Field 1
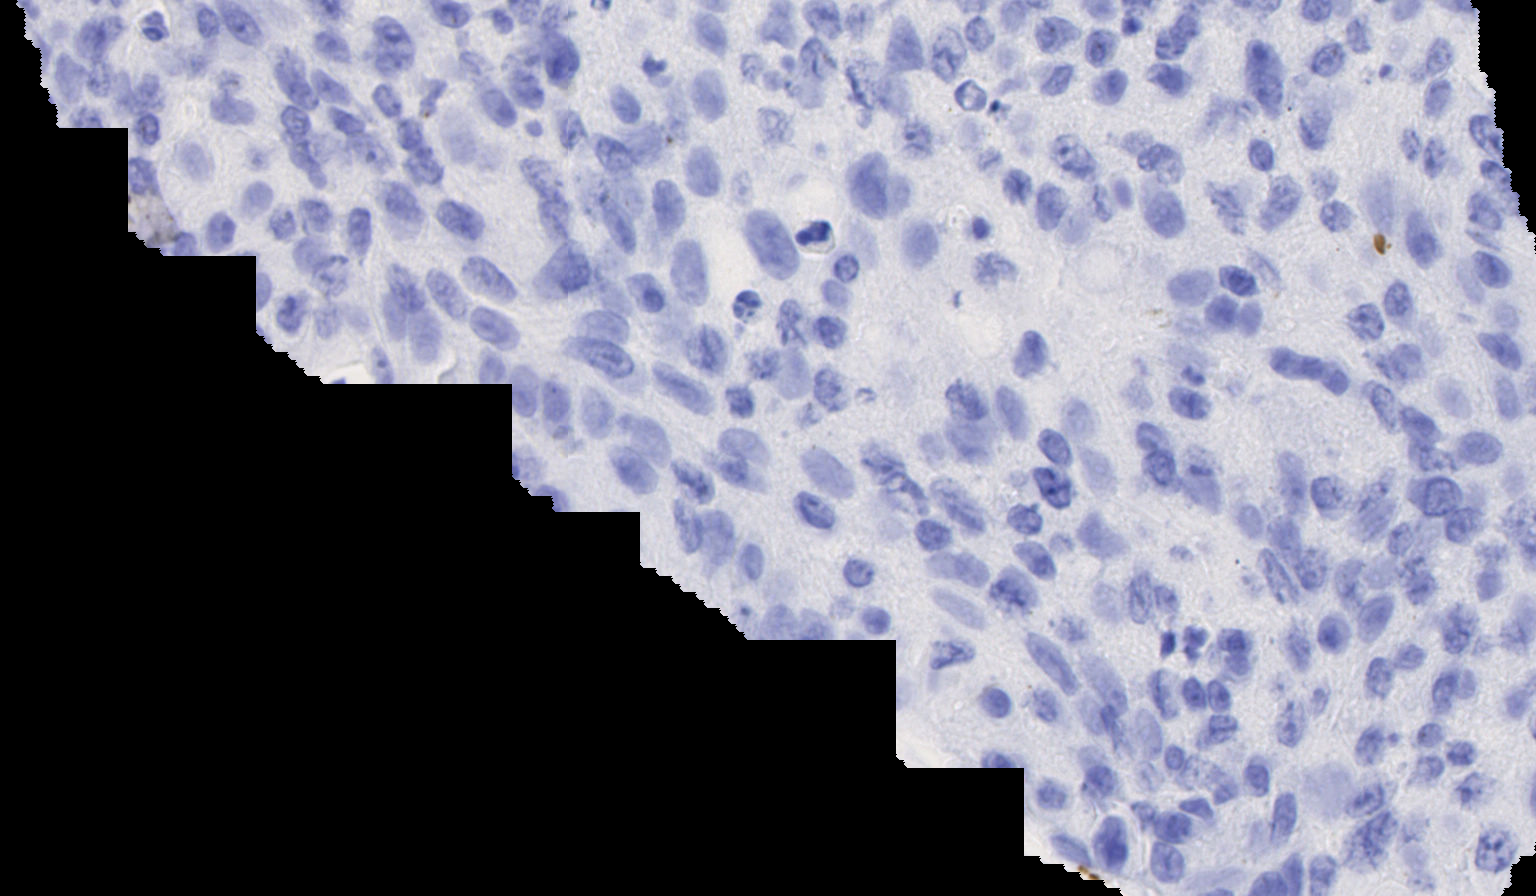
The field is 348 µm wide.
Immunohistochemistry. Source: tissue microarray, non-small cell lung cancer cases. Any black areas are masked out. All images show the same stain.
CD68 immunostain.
The field consists mainly of tumor tissue.
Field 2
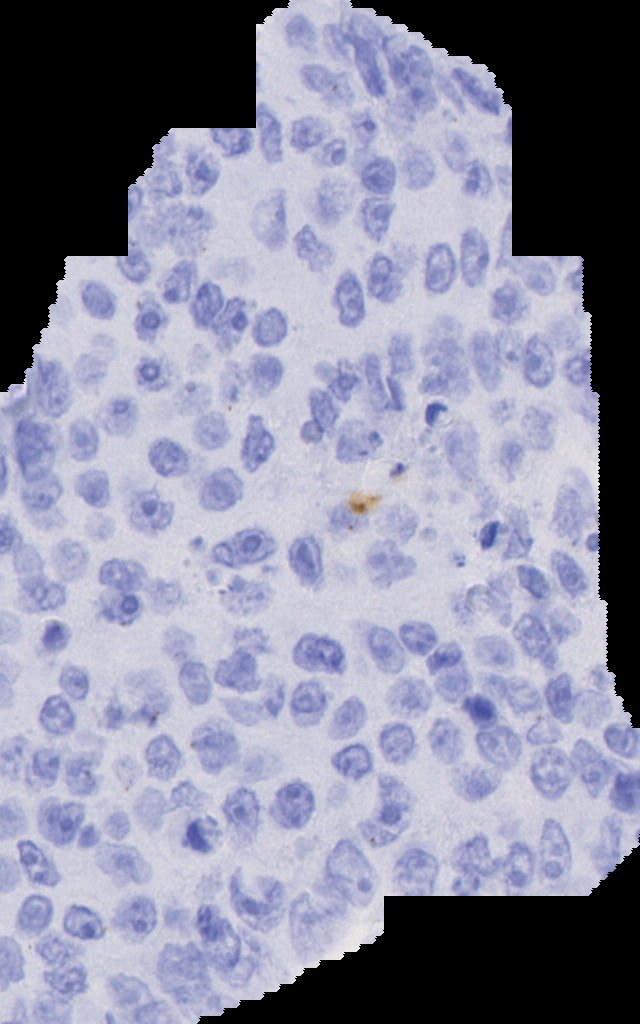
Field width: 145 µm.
Predominantly tumor tissue.
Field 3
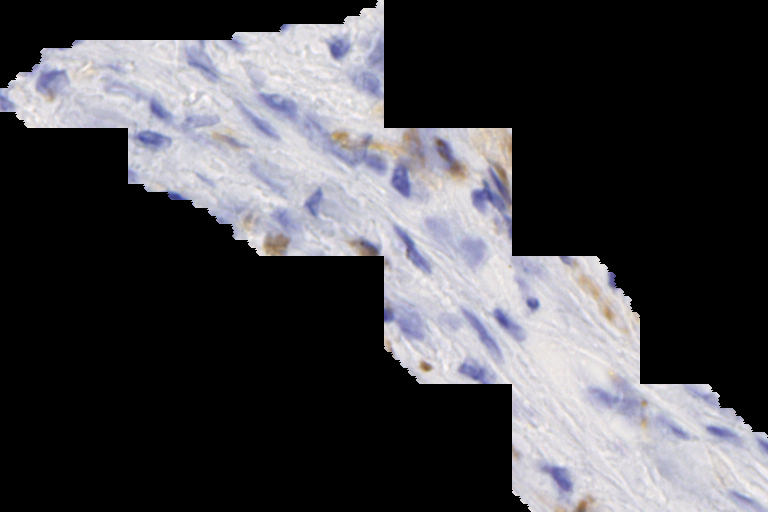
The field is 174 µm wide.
This field shows stromal tissue.